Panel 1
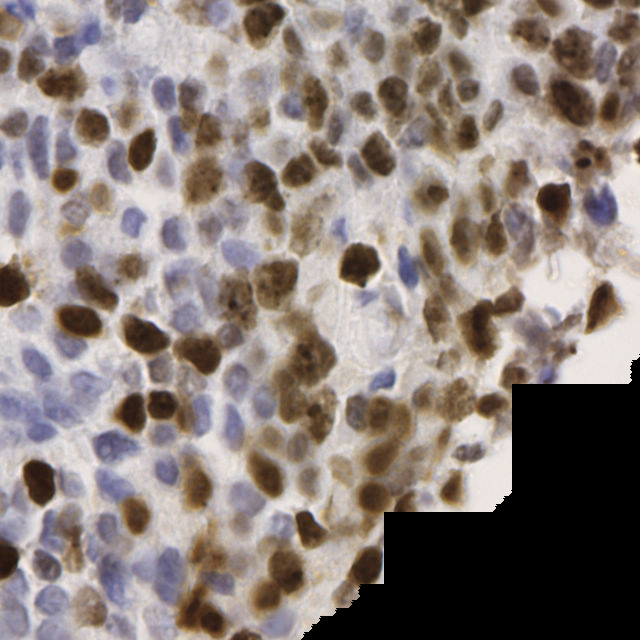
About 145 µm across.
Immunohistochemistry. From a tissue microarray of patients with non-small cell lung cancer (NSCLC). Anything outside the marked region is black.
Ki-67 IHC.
Predominantly tumor cells.
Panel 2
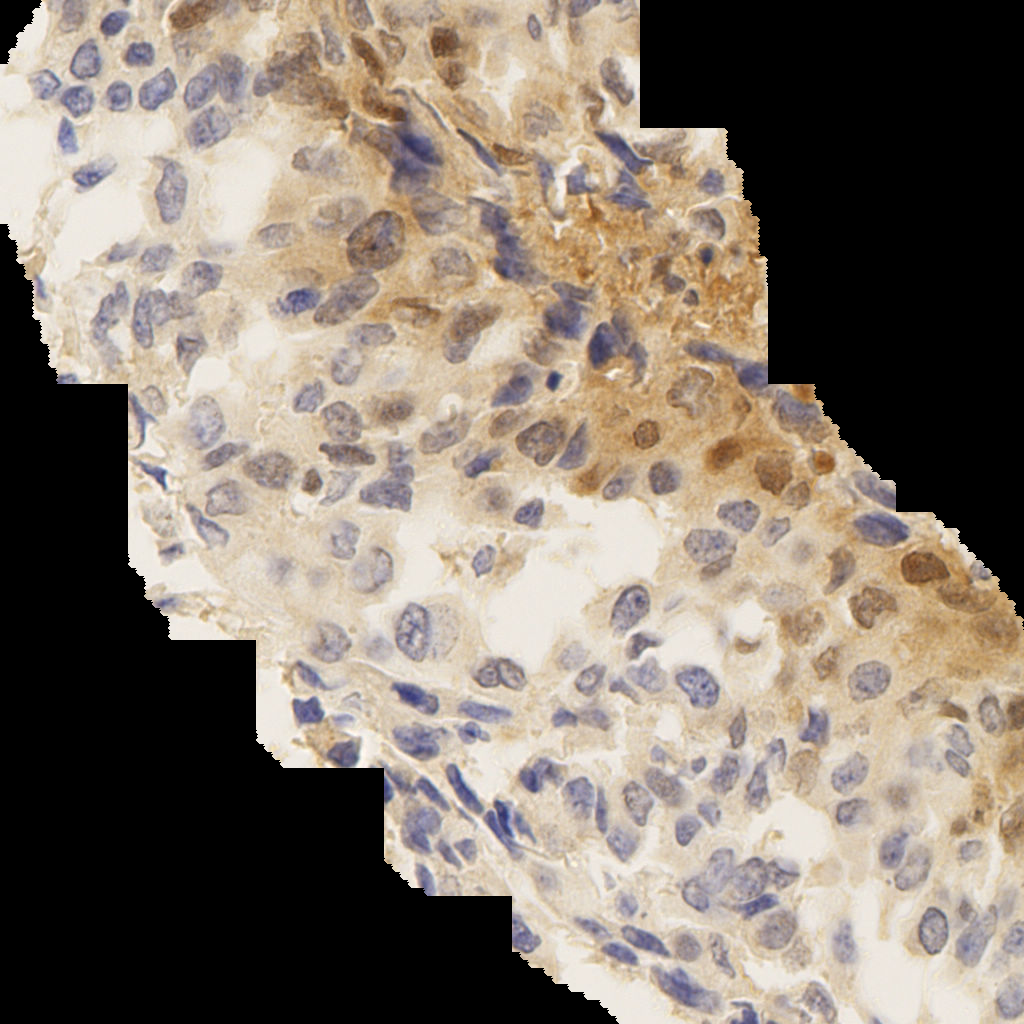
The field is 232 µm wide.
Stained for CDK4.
Tissue type: tumor cells.
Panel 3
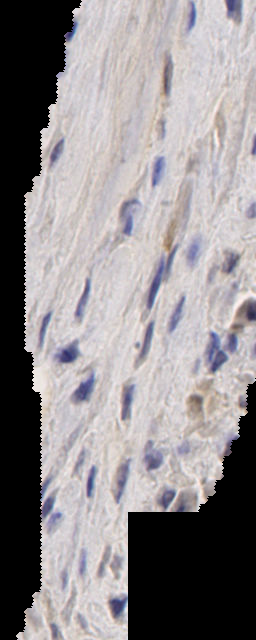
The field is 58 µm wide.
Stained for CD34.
Tissue type: stromal tissue.